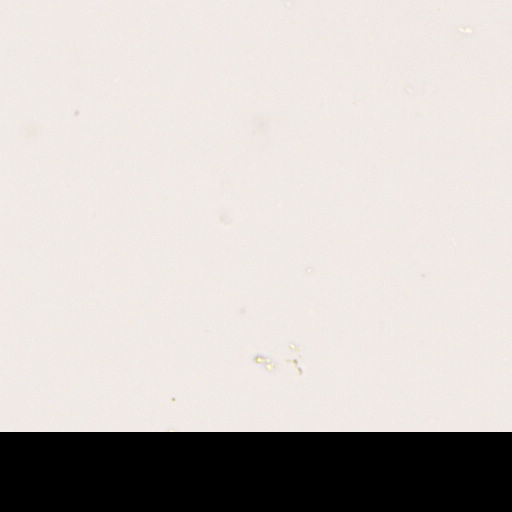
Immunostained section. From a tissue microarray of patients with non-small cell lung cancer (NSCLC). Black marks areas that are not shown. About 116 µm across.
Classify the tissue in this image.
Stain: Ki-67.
Background.